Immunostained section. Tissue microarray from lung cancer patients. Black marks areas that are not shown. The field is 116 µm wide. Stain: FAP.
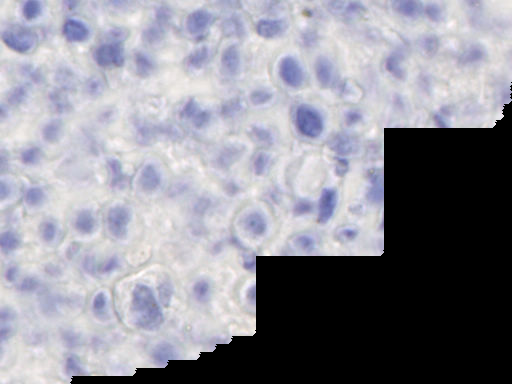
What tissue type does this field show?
Tumor.